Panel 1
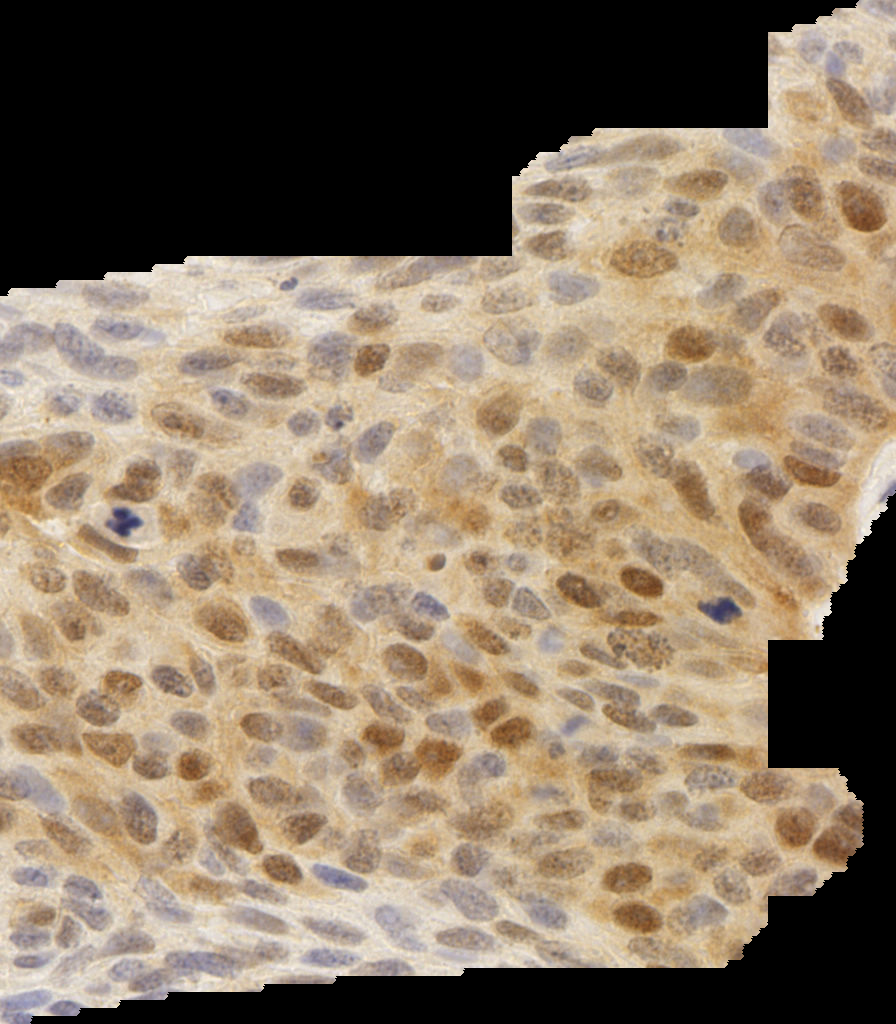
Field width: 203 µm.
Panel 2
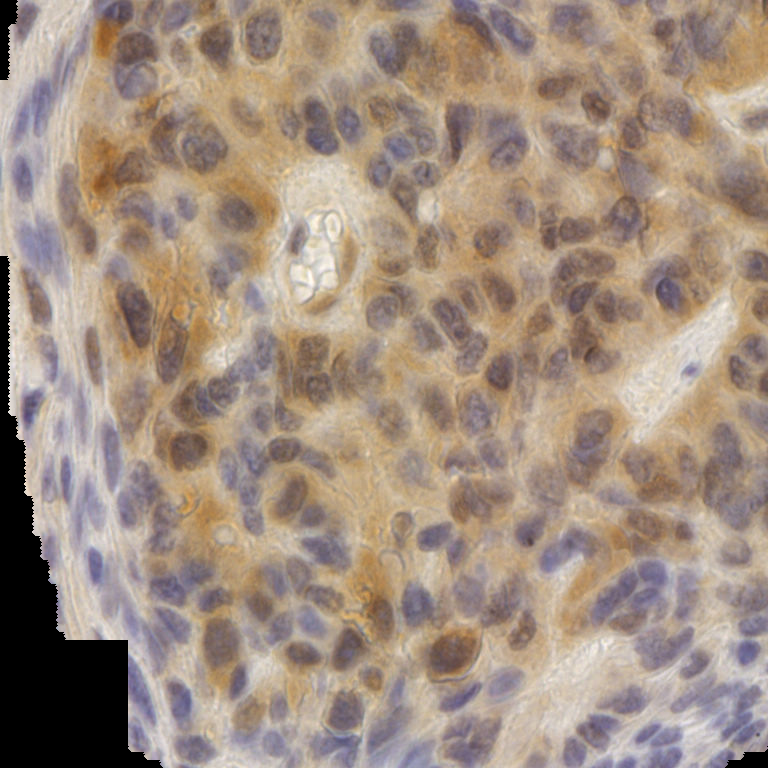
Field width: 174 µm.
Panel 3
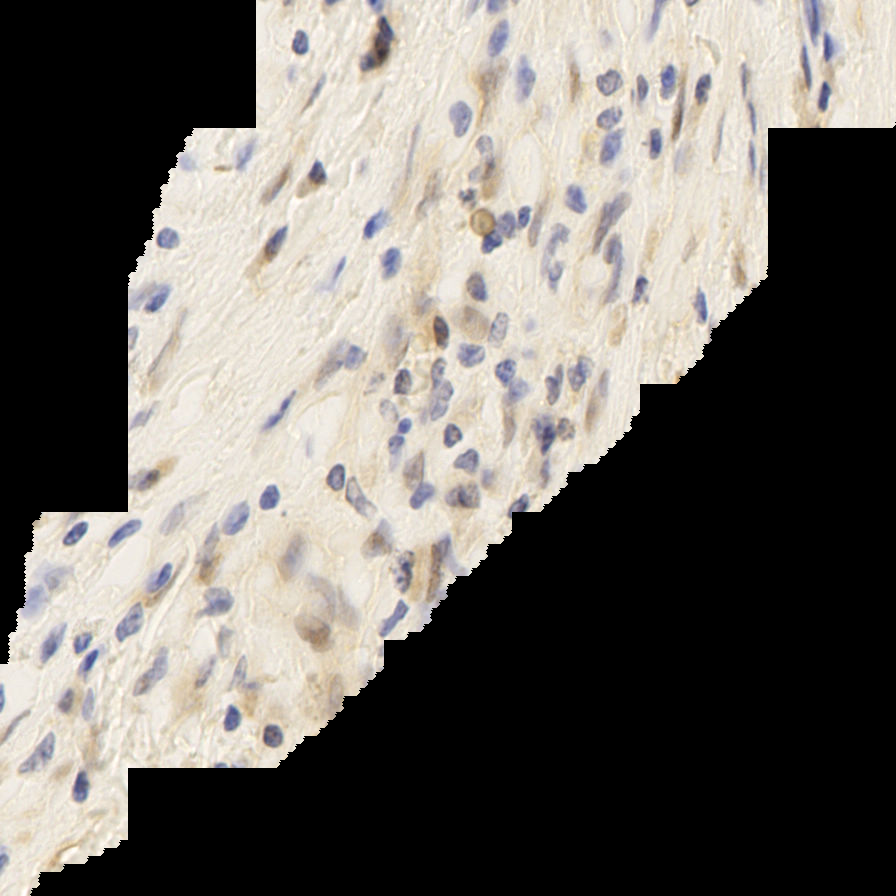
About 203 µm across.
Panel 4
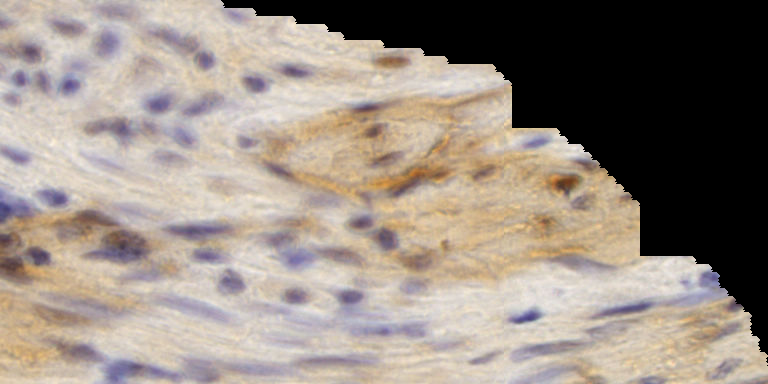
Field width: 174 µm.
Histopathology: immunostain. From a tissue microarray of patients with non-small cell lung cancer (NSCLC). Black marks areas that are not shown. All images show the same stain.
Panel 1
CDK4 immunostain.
This field shows tumor tissue.
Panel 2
The region was marked as tumor tissue.
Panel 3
This field shows stromal tissue.
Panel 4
The region was marked as stromal tissue.